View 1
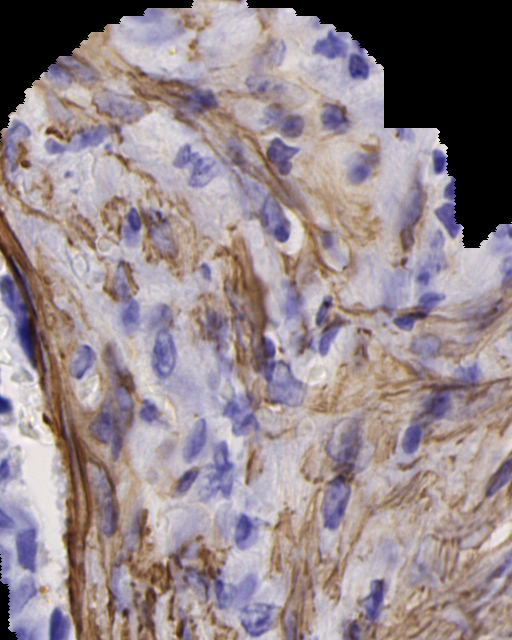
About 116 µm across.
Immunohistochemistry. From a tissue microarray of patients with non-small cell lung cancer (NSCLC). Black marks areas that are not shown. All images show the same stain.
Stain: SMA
Tissue: stroma
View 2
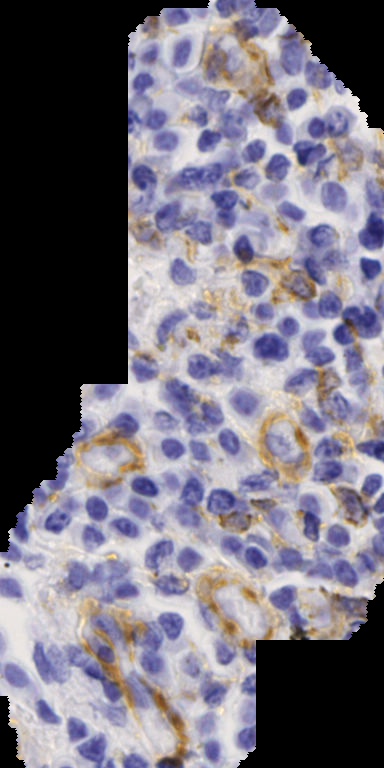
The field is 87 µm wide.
Tissue: immune cells